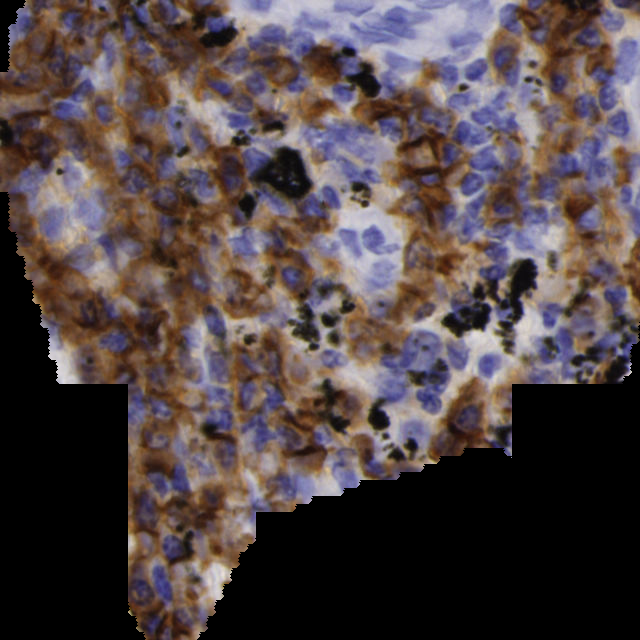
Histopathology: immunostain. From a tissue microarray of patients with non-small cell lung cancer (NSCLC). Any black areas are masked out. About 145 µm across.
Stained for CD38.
The field consists mainly of immune cells.